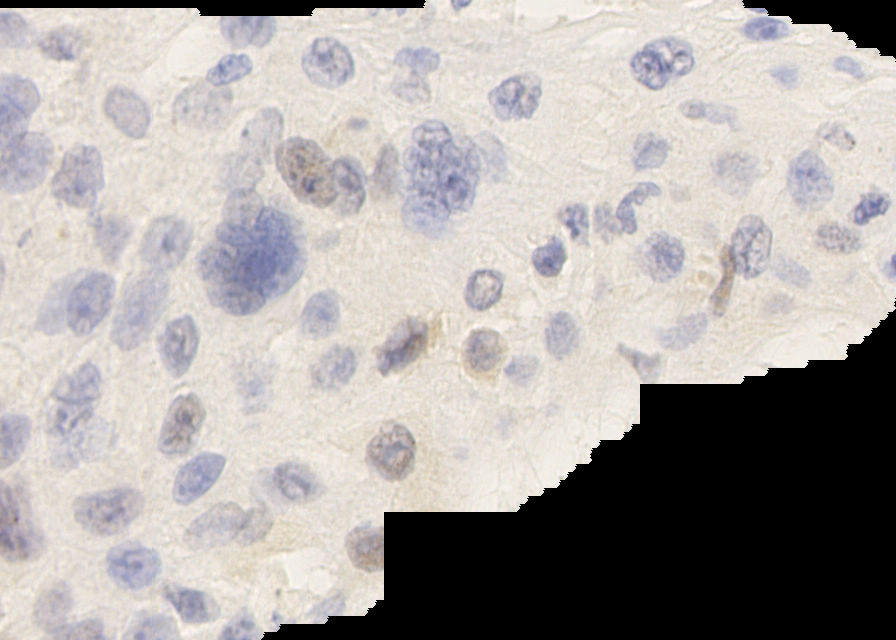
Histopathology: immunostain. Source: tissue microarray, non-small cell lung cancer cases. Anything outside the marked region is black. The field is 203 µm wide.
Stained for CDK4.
This field shows tumor cells.